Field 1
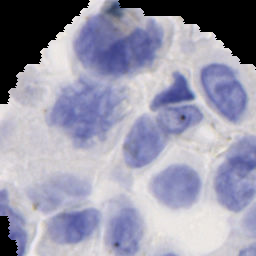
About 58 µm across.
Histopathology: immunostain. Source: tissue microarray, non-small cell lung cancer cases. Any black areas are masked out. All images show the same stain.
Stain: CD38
Tissue: tumor
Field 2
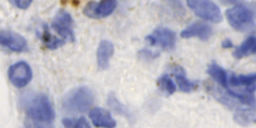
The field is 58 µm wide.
Tissue: alveoli